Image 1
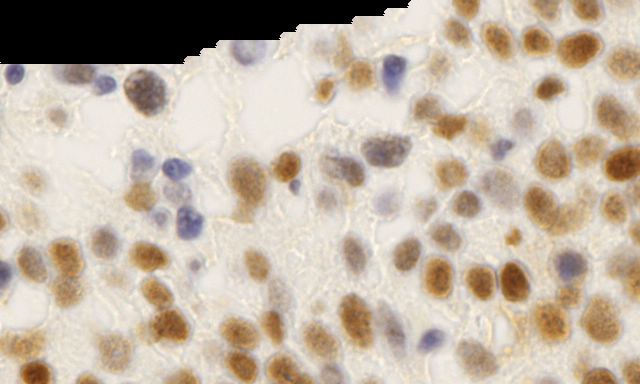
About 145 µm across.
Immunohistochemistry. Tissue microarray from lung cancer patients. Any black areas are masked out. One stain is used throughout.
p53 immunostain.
This field shows tumor.
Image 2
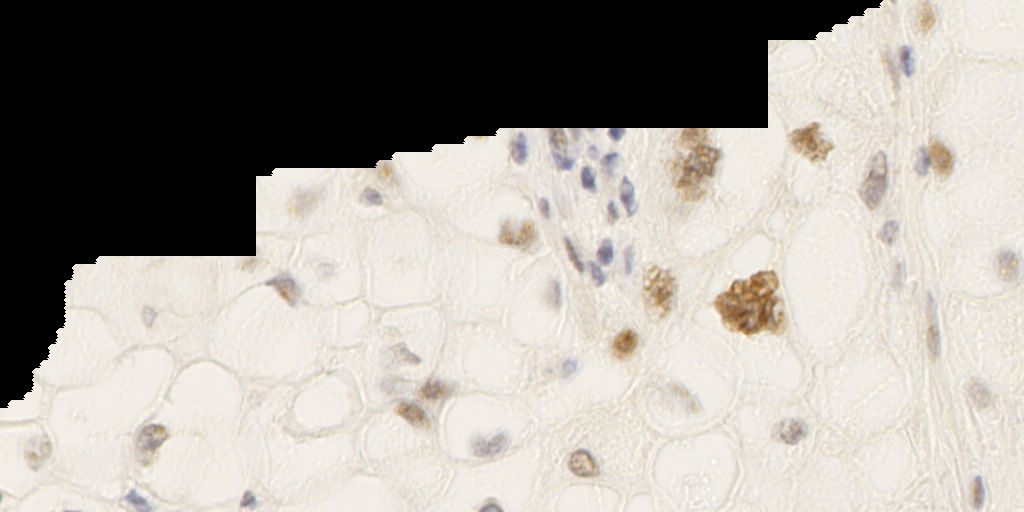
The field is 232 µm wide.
The region was marked as tumor.